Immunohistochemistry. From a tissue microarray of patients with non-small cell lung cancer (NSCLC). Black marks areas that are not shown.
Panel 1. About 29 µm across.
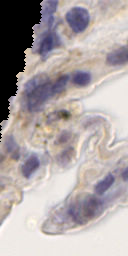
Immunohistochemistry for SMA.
The region was marked as alveoli.
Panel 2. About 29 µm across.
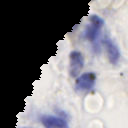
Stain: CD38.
Alveoli.